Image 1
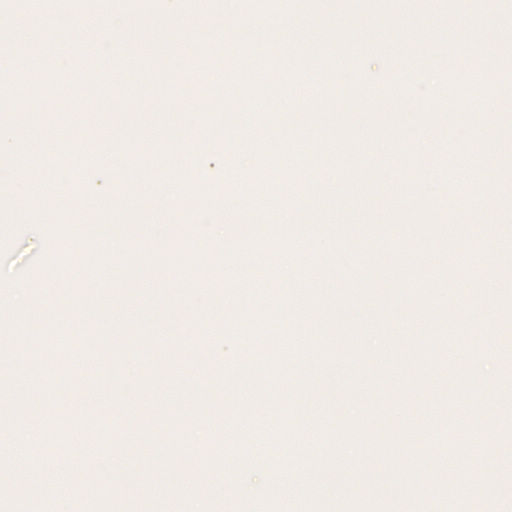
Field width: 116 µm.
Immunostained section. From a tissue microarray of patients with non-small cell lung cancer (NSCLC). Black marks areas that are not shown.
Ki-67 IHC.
Background.
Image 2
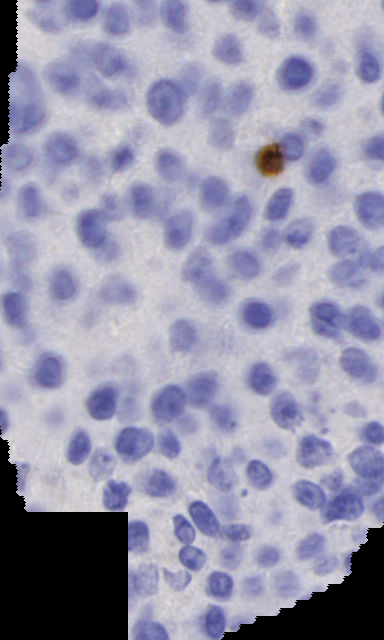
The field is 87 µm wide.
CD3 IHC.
The region was marked as tumor.
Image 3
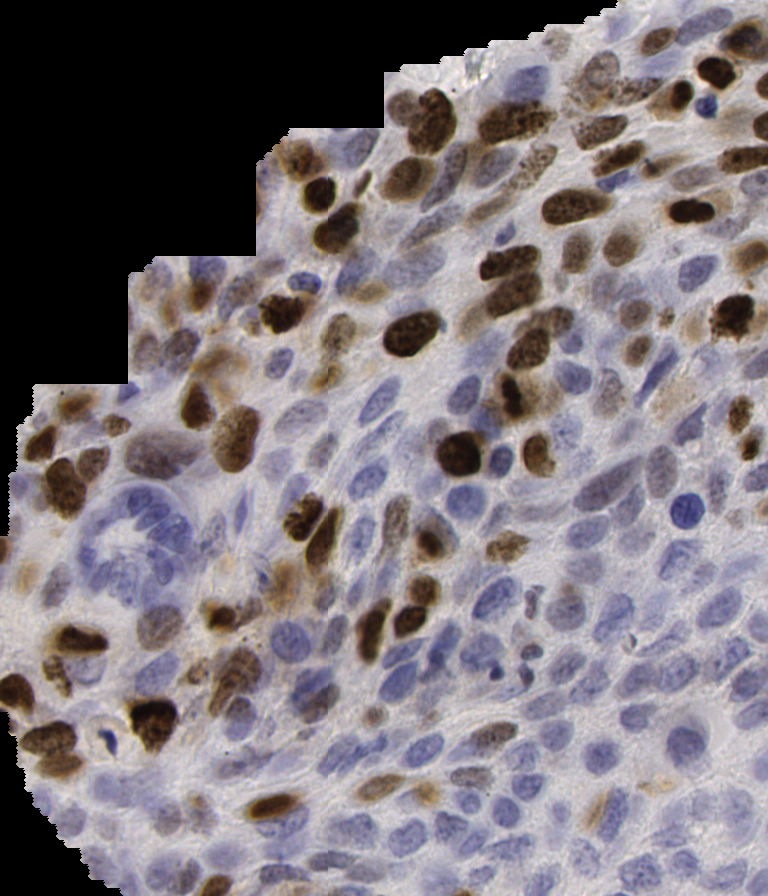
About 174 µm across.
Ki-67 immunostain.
Tumor.
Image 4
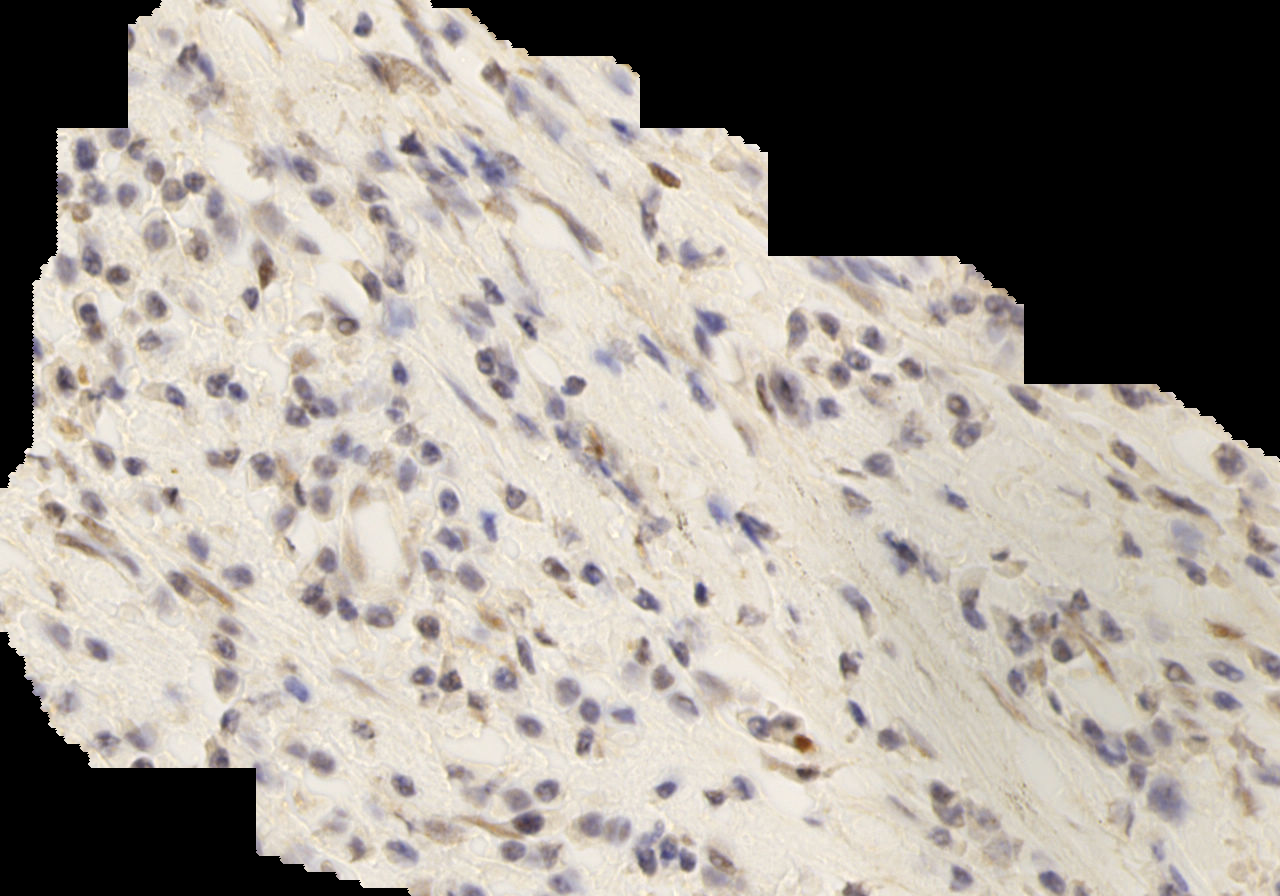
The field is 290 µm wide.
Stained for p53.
Stromal tissue.
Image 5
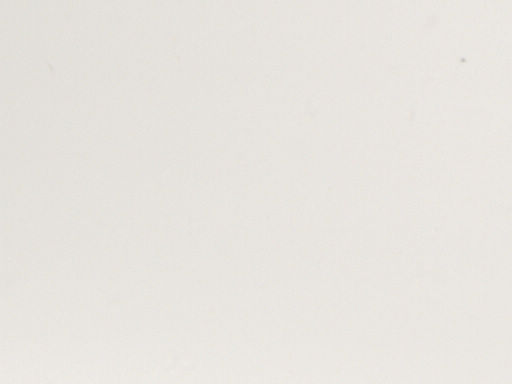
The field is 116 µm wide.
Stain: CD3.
Tissue type: background.